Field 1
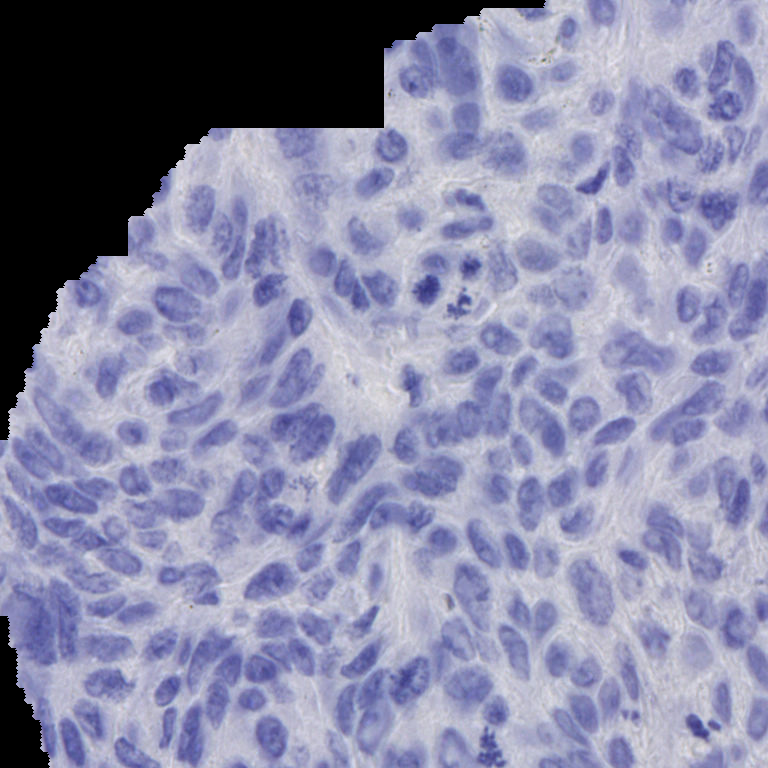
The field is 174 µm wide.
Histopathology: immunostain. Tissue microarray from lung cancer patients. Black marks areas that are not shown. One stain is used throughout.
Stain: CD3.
This field shows tumor tissue.
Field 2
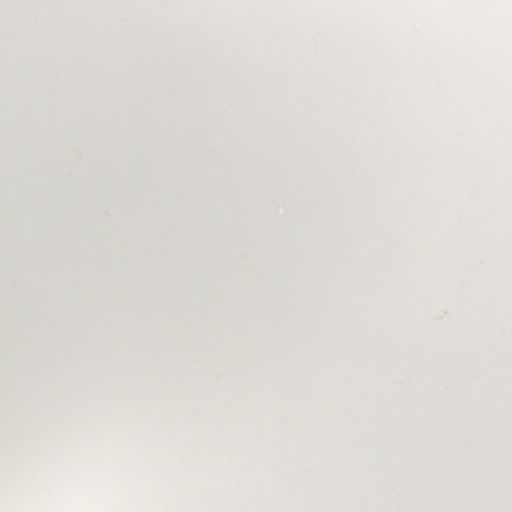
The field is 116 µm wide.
Background.
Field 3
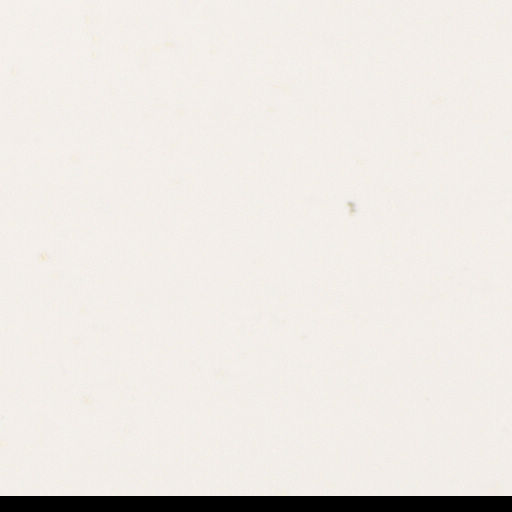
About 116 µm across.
Tissue type: background.
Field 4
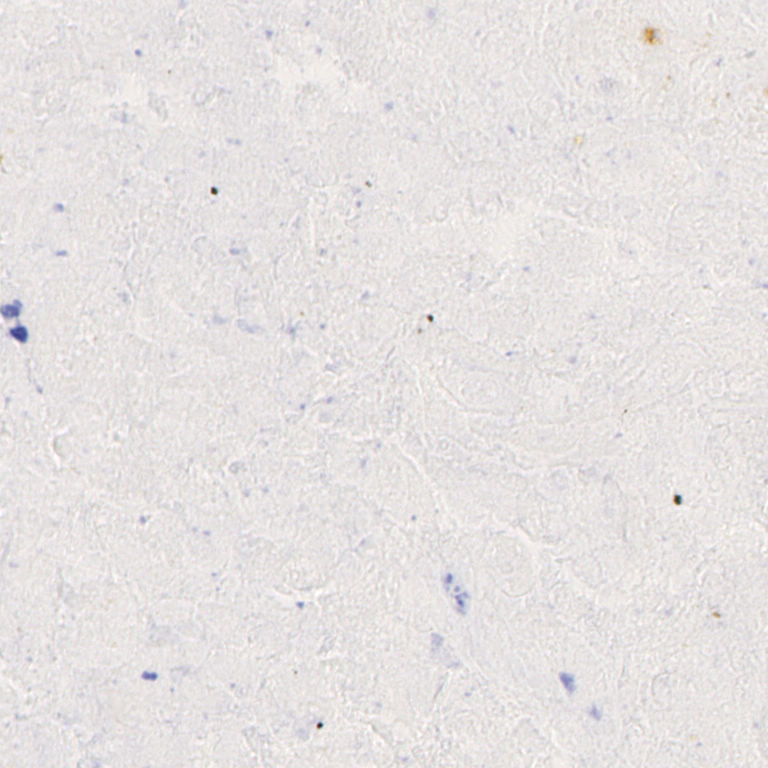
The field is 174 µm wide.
The field consists mainly of necrotic tissue.
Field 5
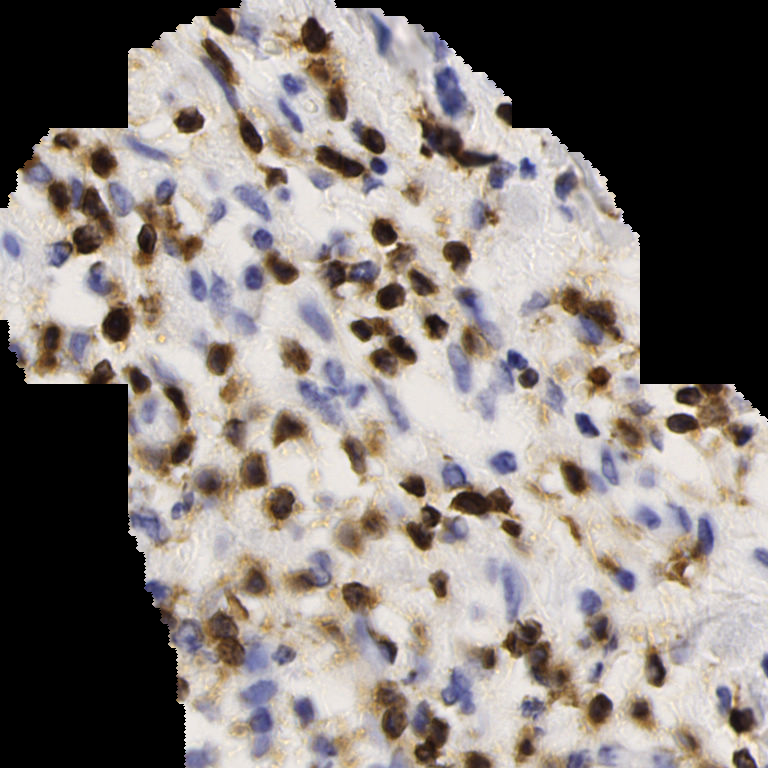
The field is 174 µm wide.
The region was marked as immune cells.
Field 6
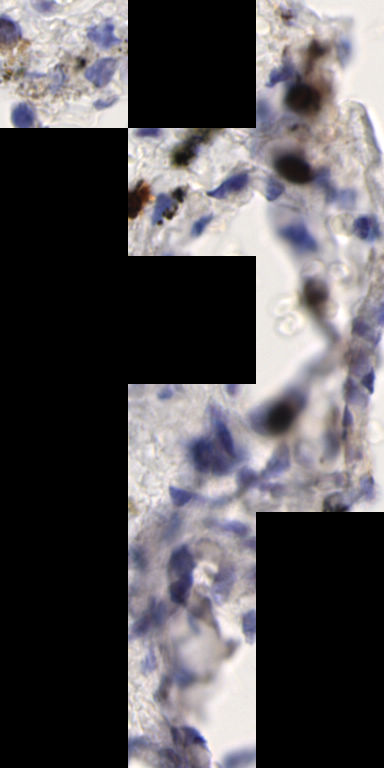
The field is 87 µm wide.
The region was marked as alveolar tissue.